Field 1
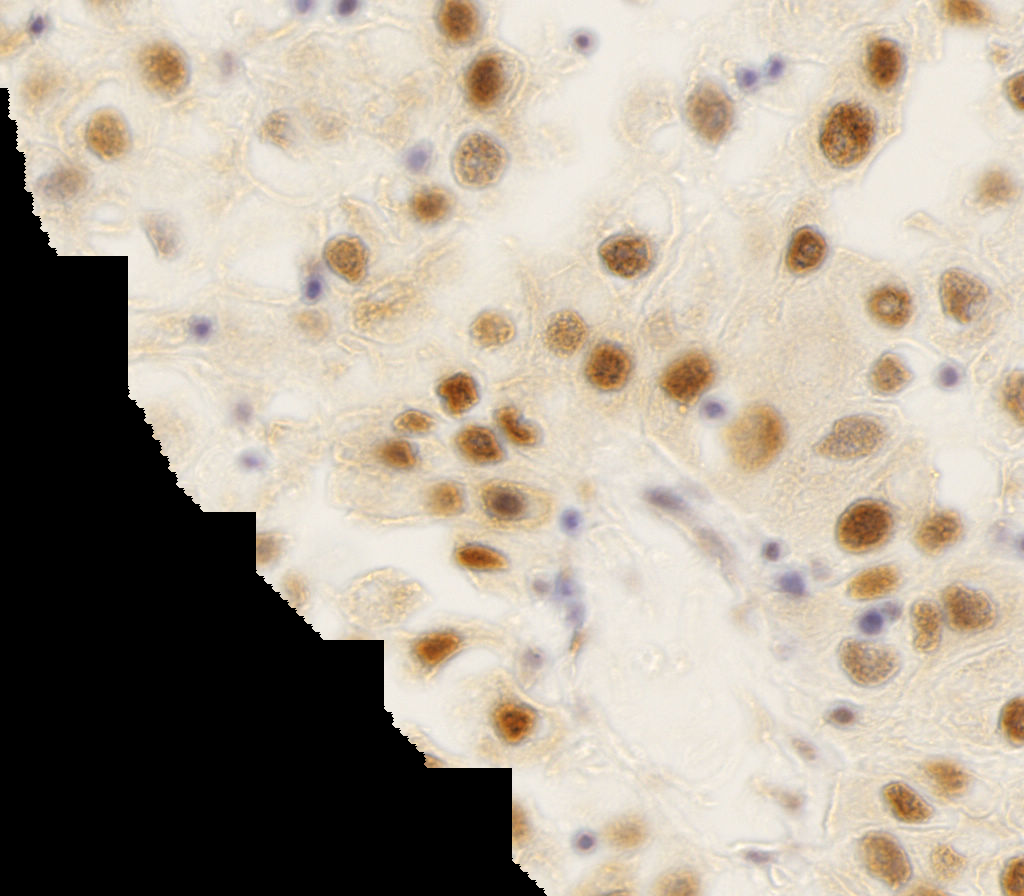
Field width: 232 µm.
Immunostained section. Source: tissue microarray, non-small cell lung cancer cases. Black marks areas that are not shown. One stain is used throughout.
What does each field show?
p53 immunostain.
Tumor.
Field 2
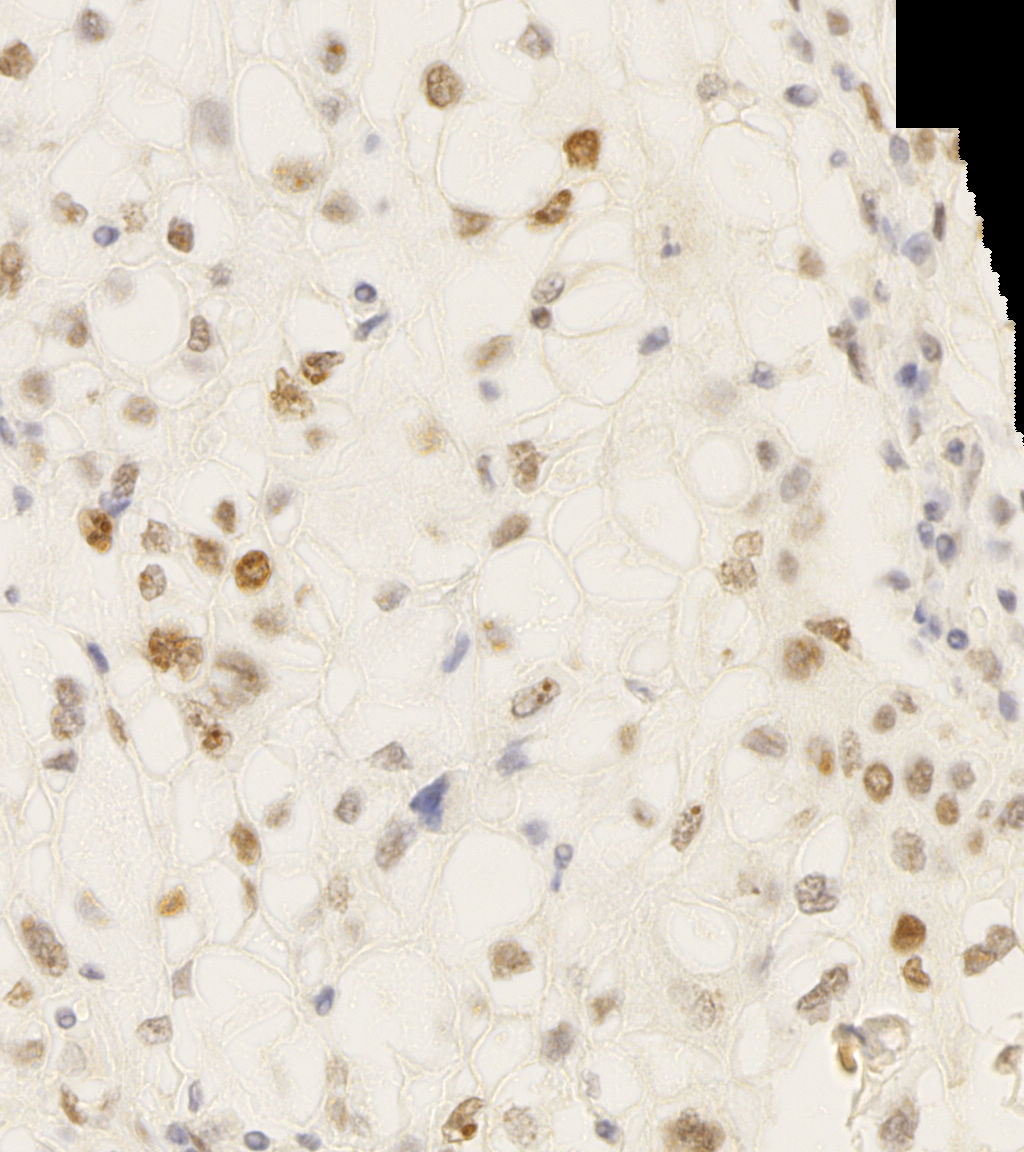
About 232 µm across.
Tumor.
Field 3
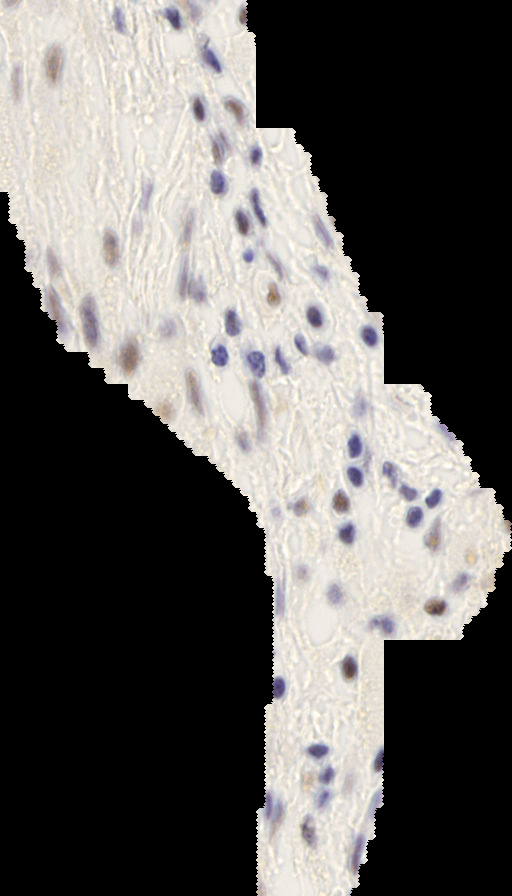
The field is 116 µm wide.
Stromal tissue.